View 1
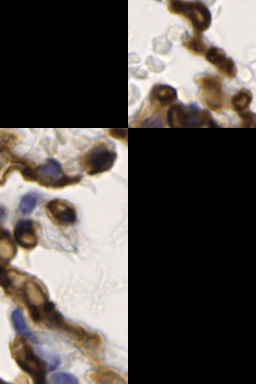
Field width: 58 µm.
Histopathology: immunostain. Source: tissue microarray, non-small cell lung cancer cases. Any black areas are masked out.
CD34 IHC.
The region was marked as alveoli.
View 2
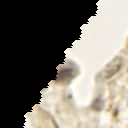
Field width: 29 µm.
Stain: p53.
Alveoli.
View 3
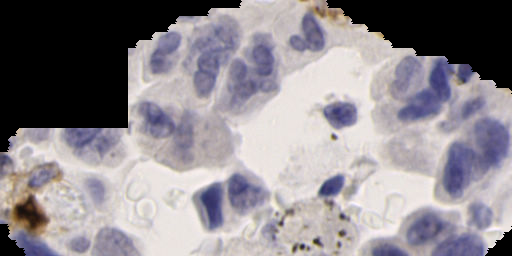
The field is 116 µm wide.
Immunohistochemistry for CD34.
The field consists mainly of tumor cells.
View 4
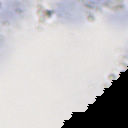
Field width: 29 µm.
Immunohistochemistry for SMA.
Tissue type: tumor cells.
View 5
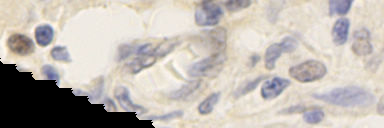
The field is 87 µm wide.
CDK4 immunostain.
This field shows stromal tissue.
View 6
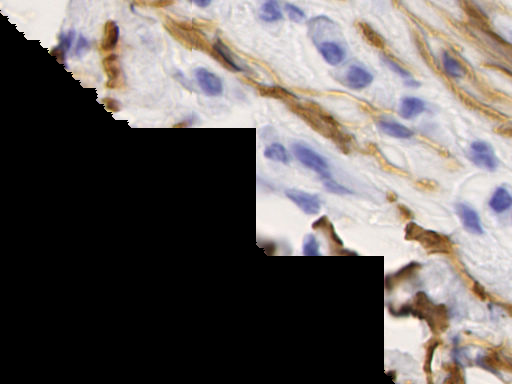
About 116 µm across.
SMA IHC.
This field shows stromal tissue.